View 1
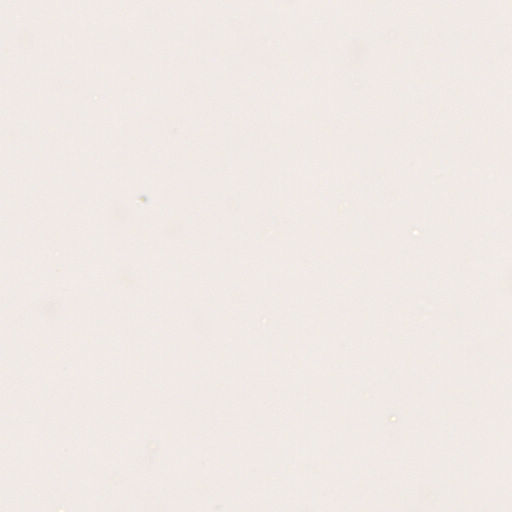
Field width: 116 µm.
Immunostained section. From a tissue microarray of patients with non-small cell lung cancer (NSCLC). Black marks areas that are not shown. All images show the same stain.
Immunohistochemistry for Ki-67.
Background.
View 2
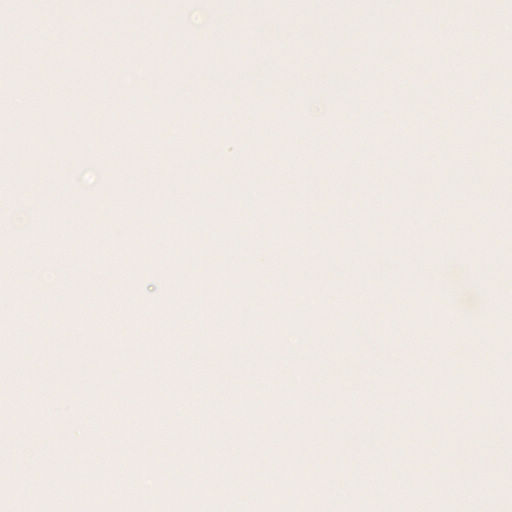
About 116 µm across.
Labeled "background".